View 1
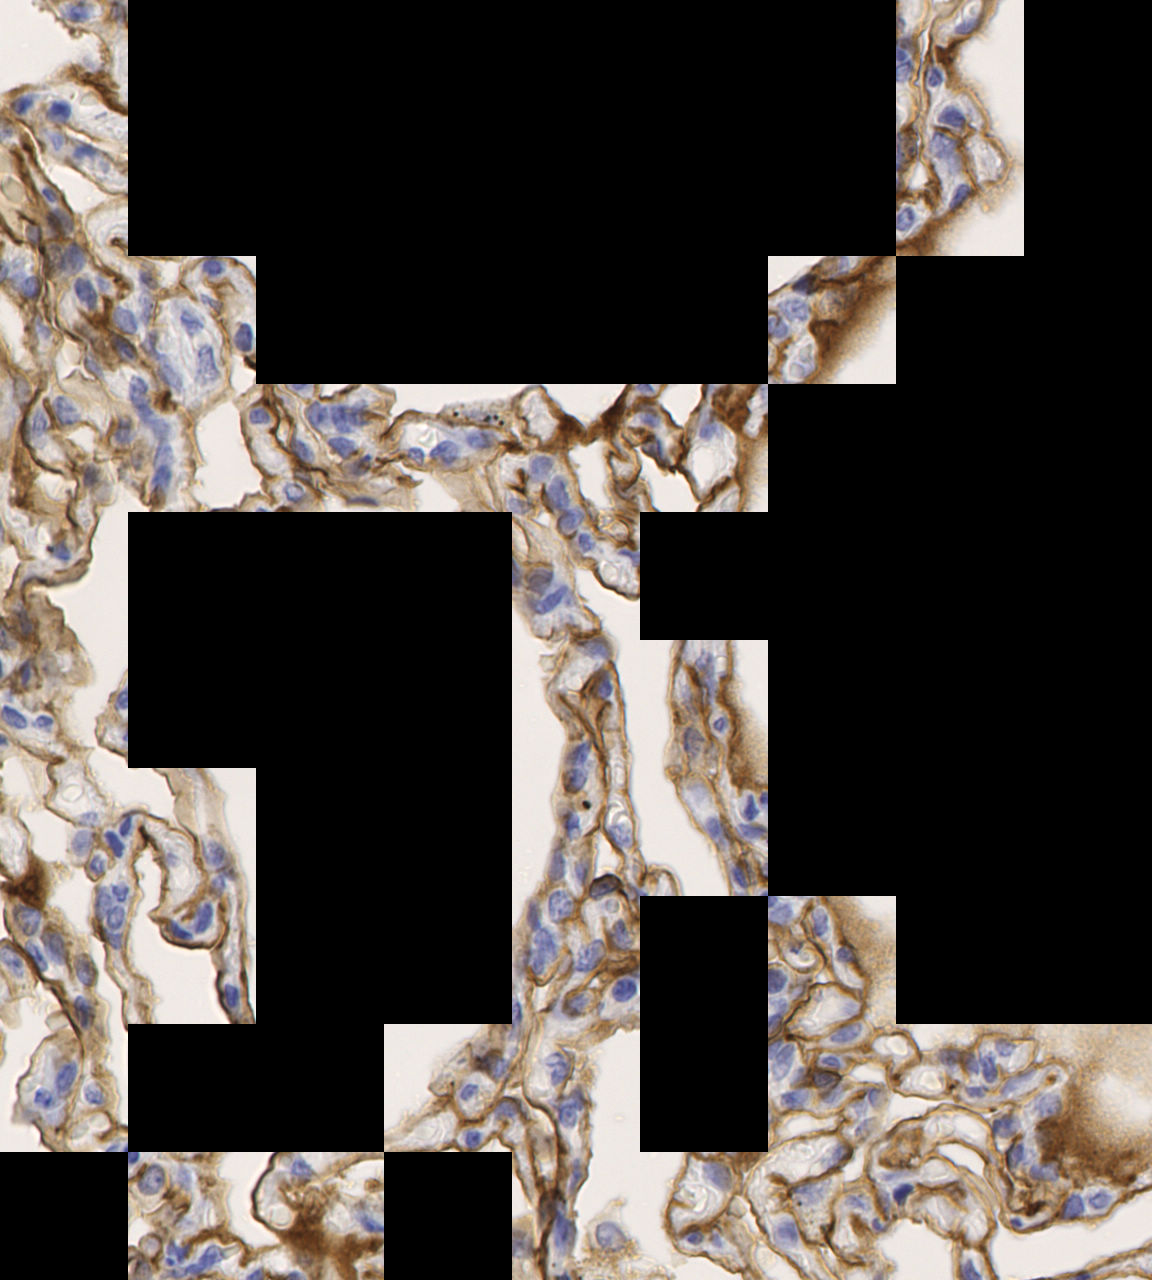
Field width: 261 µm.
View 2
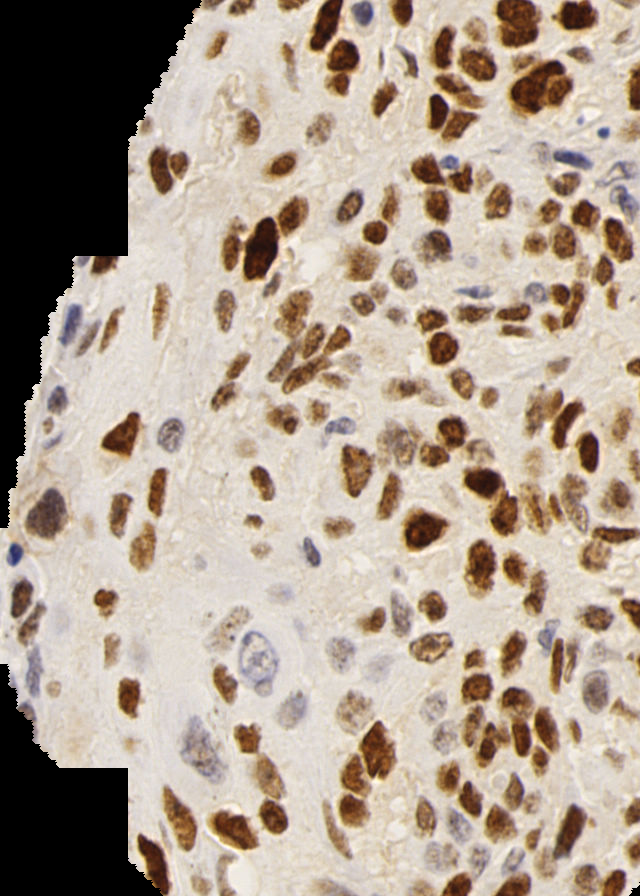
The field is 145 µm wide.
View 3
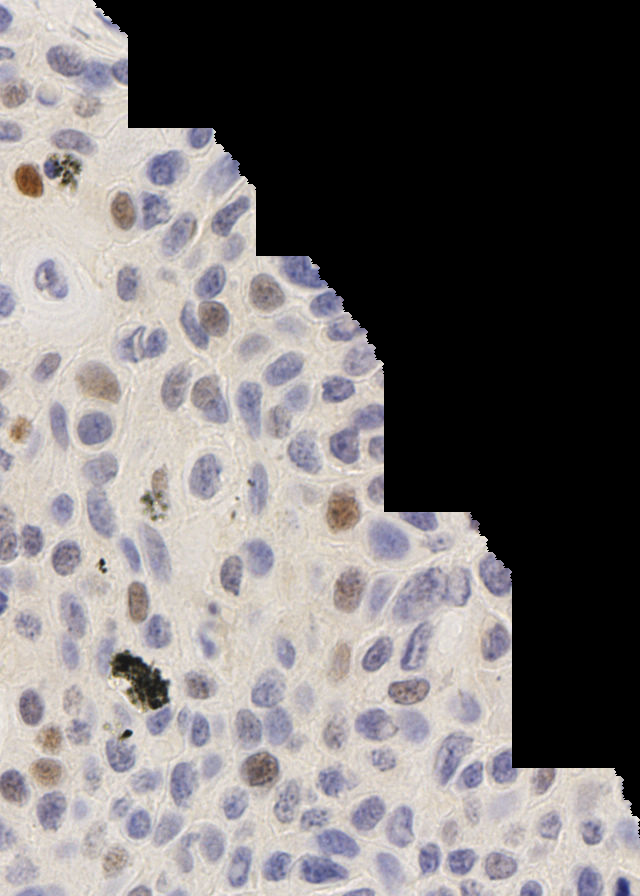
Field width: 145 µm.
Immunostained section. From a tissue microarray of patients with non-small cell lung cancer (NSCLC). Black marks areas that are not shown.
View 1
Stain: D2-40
Tissue: alveoli
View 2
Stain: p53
Tissue: tumor
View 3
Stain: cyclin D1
Tissue: tumor